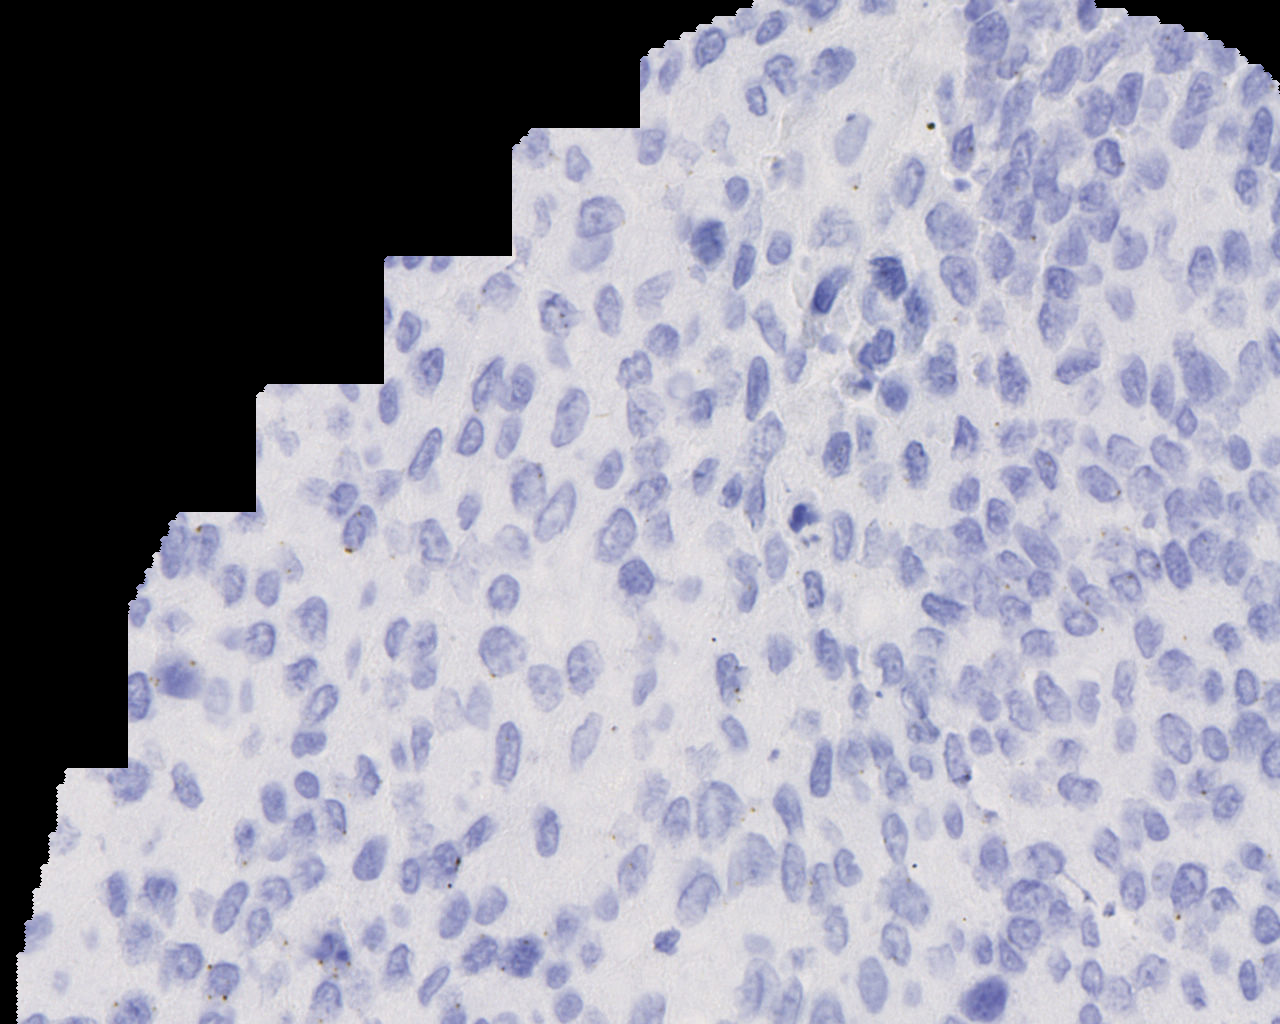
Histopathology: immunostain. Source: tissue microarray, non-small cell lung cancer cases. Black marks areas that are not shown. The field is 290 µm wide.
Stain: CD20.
This field shows tumor tissue.